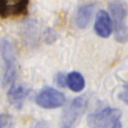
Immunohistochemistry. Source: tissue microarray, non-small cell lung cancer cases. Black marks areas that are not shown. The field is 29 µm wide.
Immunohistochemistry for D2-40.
Predominantly alveolar tissue.